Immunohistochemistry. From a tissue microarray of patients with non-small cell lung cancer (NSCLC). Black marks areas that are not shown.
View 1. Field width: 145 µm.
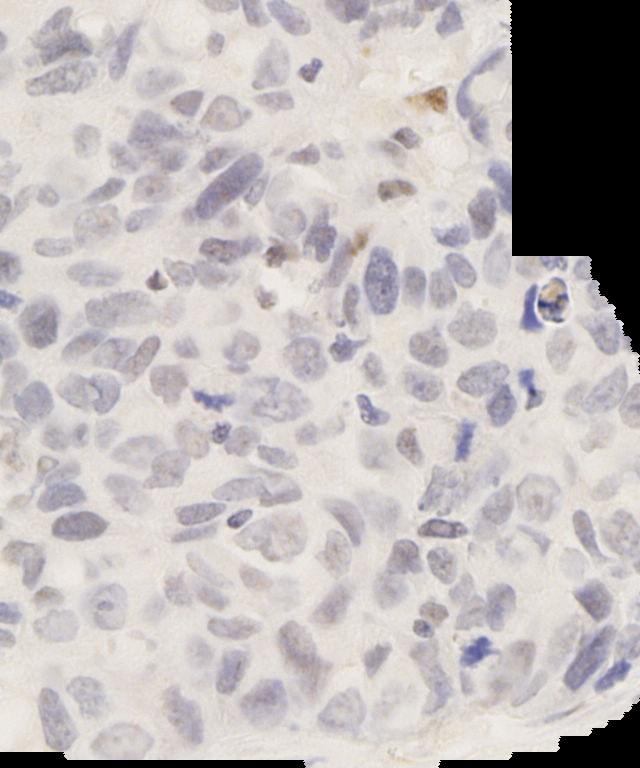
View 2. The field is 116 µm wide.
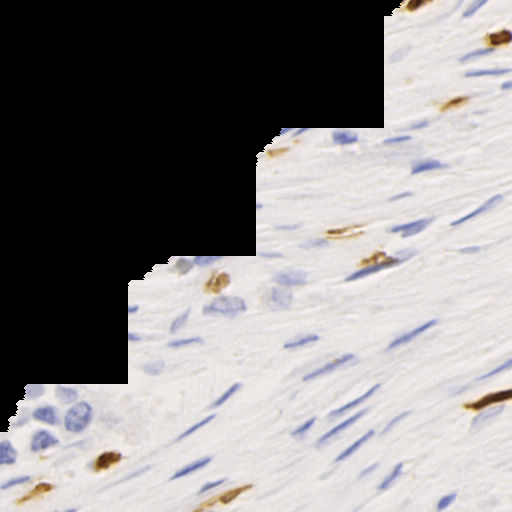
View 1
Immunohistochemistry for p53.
{"tissue": "tumor"}
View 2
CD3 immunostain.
{"tissue": "stroma"}